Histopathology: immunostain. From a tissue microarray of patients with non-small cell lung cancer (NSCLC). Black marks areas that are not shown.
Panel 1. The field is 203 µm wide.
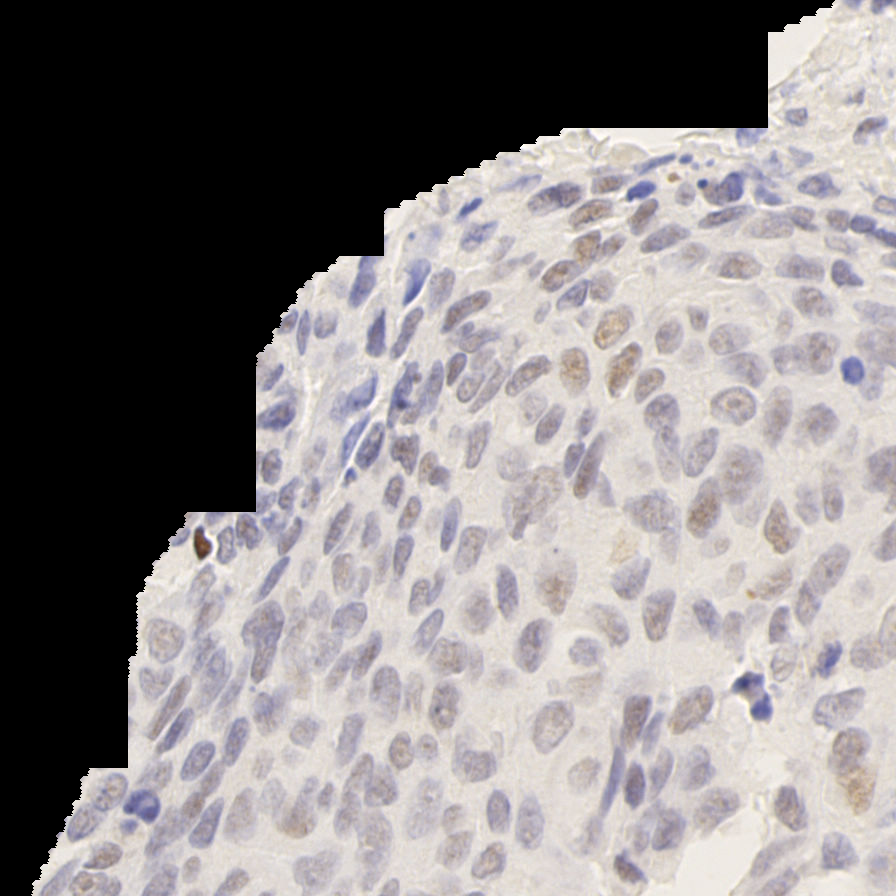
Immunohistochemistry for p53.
The region was marked as tumor.
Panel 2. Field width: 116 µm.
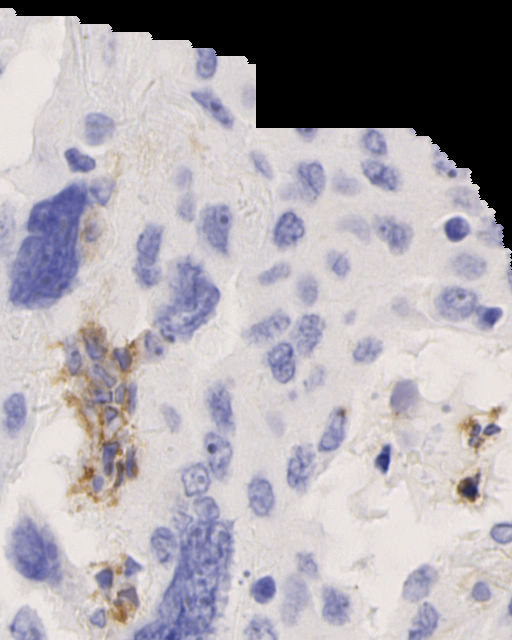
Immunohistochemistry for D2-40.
Tissue type: tumor.
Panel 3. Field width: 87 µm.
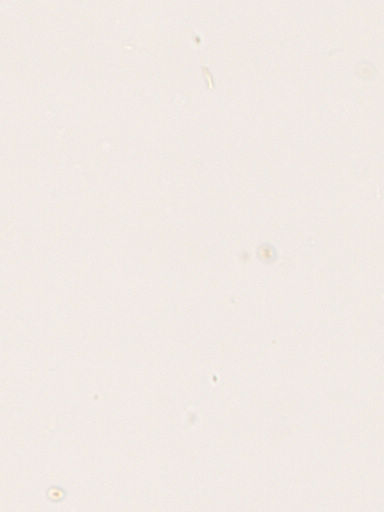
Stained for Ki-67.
Tissue type: background.